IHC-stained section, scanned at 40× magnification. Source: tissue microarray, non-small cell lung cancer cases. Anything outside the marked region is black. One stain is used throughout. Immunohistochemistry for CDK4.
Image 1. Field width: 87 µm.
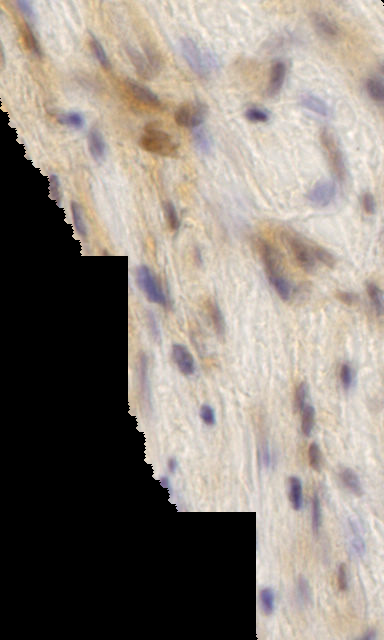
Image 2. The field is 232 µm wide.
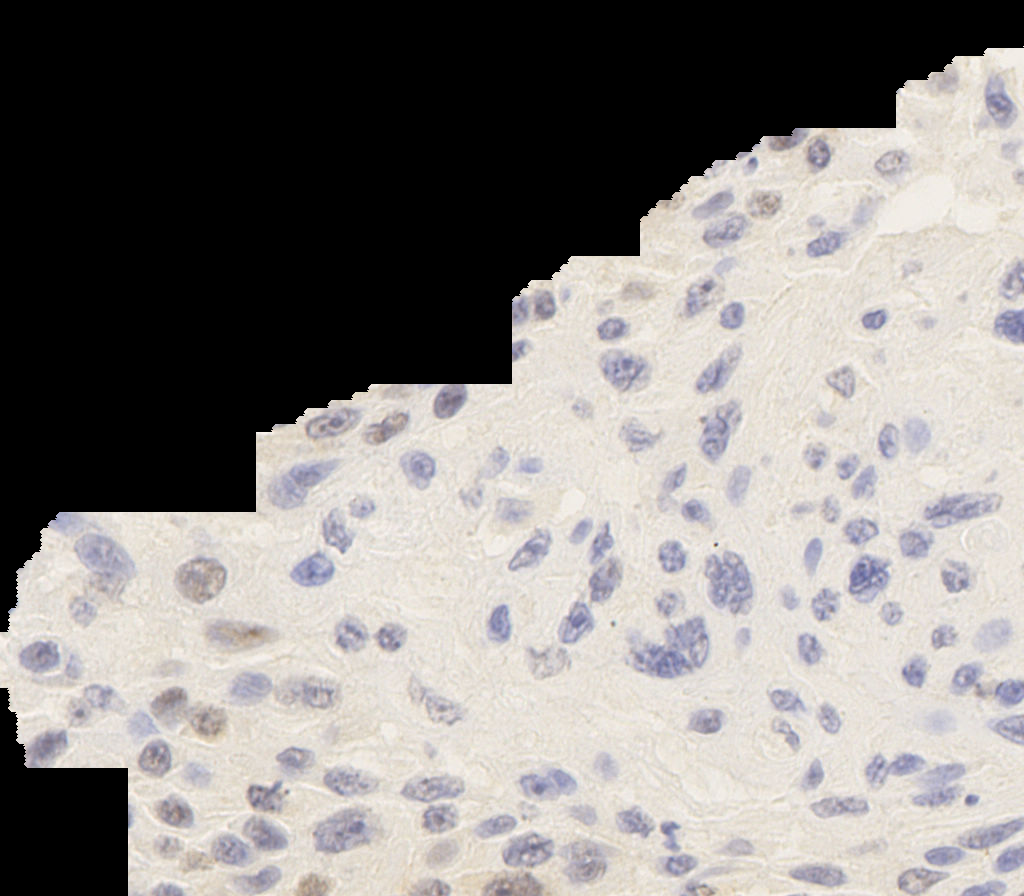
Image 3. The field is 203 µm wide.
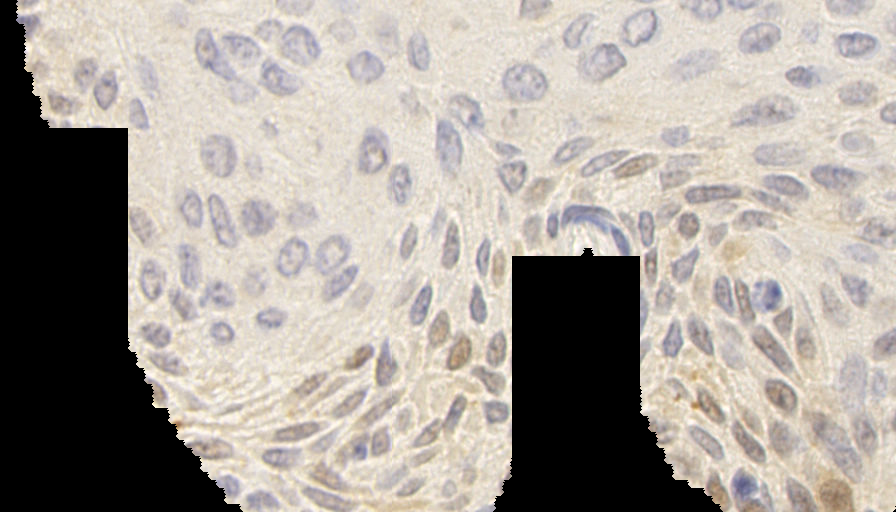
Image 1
Tissue: stroma
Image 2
Tissue: tumor
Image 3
Tissue: tumor